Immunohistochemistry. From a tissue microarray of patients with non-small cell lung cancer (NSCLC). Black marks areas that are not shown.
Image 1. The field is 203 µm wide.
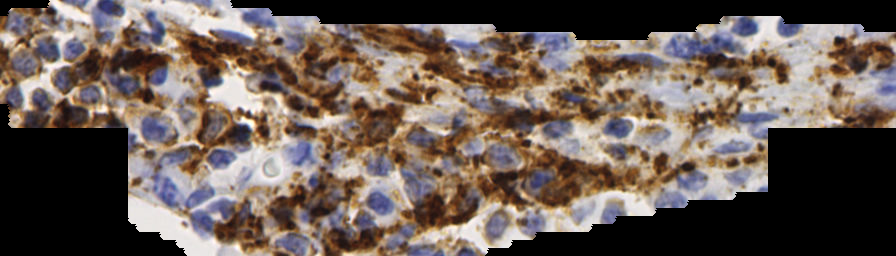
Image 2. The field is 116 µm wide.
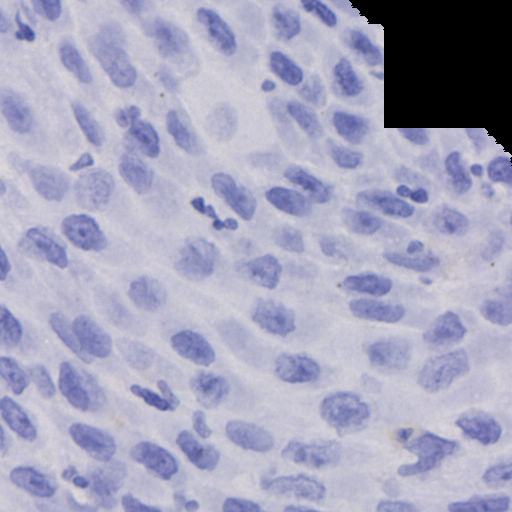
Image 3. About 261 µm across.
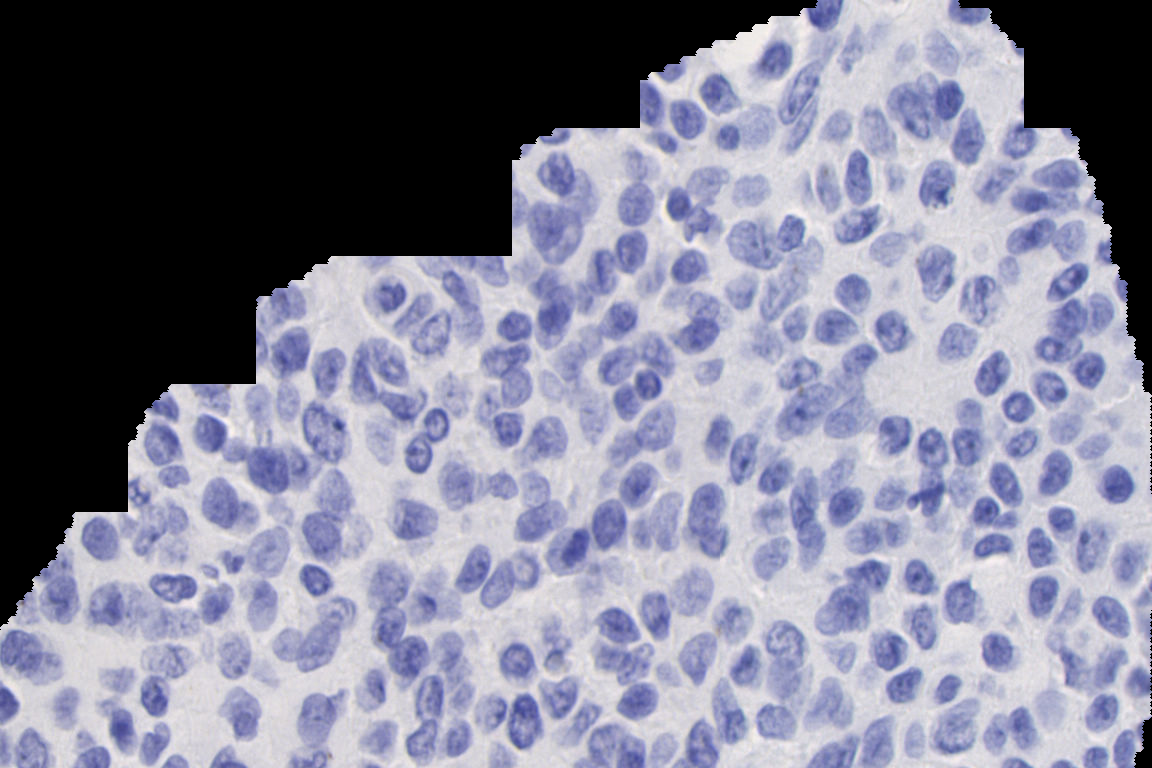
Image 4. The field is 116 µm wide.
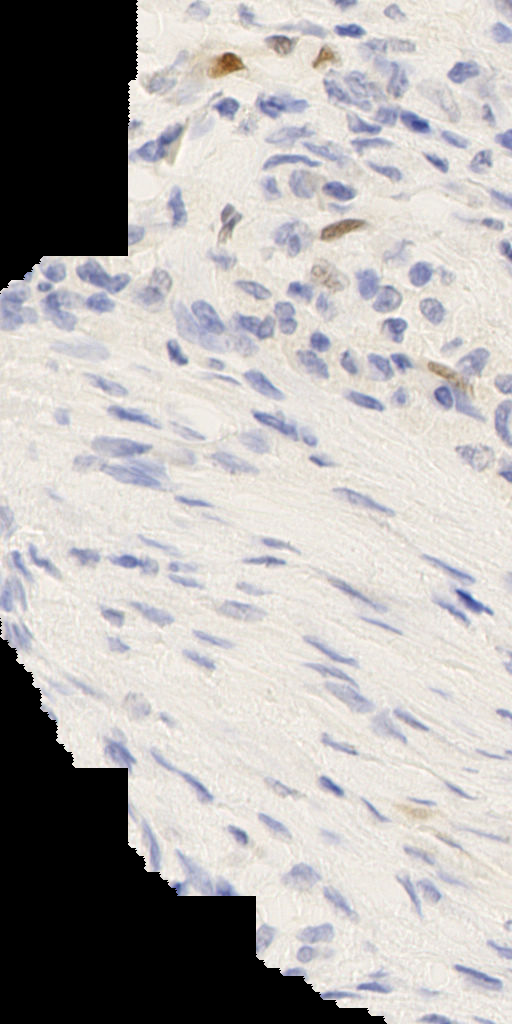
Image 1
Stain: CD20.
This field shows immune cells.
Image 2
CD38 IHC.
Tumor.
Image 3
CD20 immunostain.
Predominantly tumor.
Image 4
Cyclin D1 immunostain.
Stromal tissue.